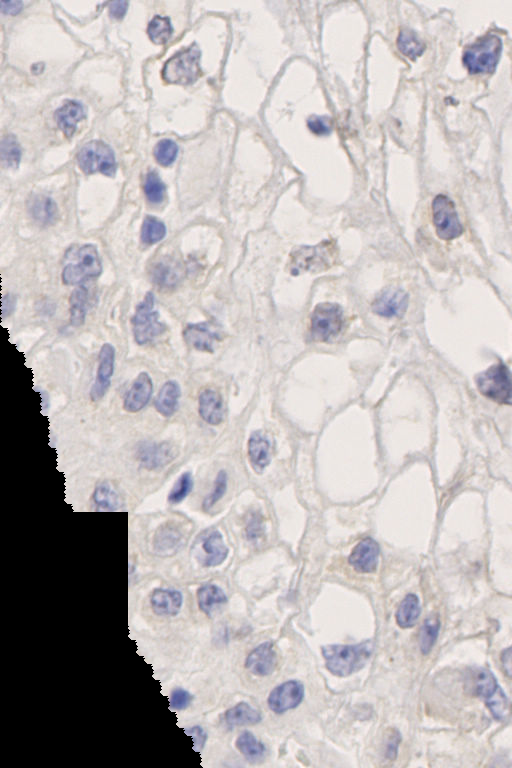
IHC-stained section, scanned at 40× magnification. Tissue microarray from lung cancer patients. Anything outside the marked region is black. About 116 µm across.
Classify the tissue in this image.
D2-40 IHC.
Tumor tissue.